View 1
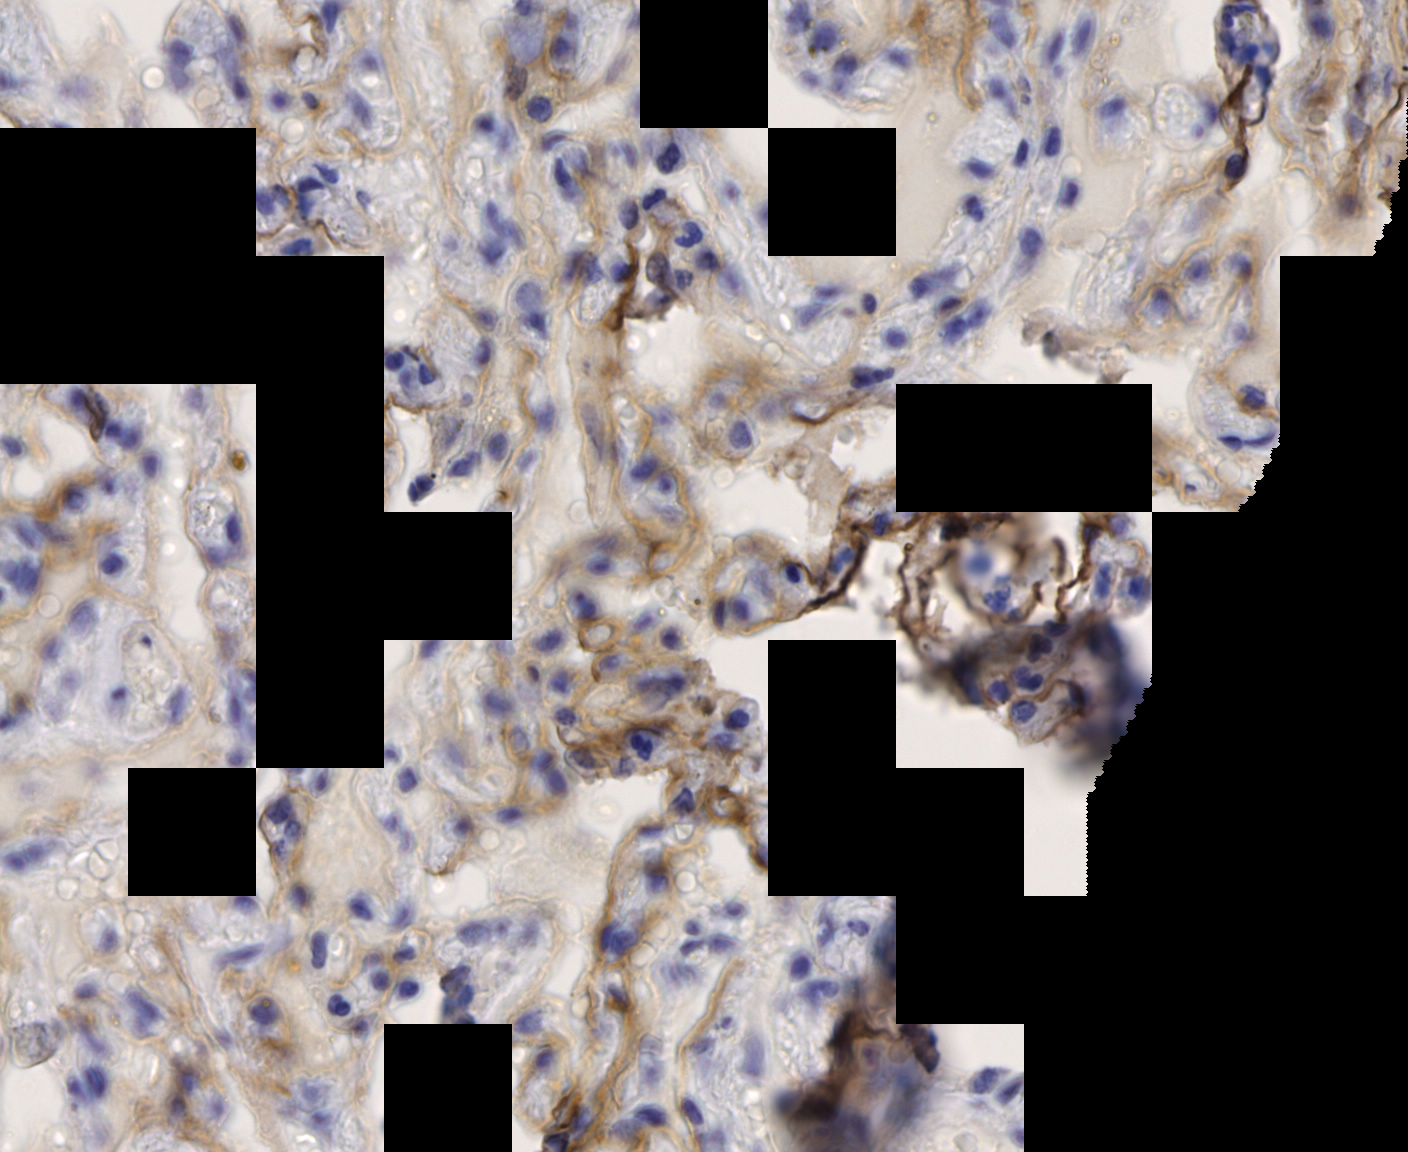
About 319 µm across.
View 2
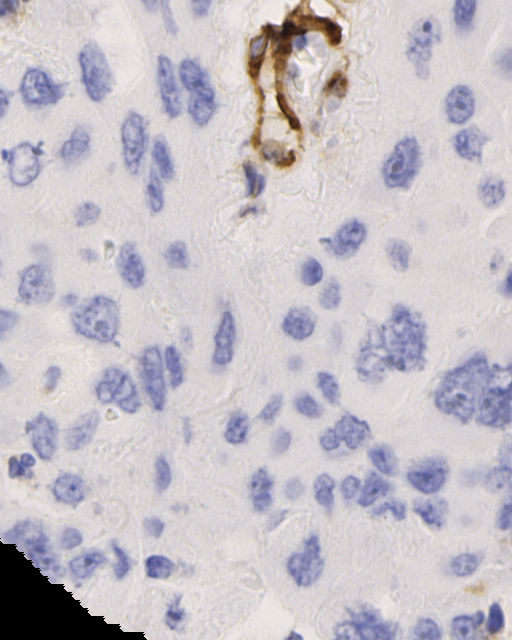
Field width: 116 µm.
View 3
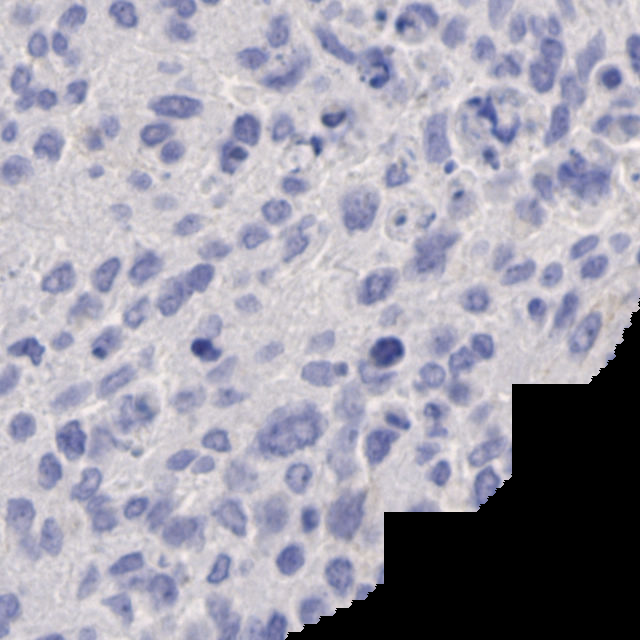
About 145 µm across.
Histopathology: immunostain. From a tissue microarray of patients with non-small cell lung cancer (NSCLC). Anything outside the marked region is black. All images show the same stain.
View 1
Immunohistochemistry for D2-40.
{"tissue": "alveoli"}
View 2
{"tissue": "tumor"}
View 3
{"tissue": "tumor"}